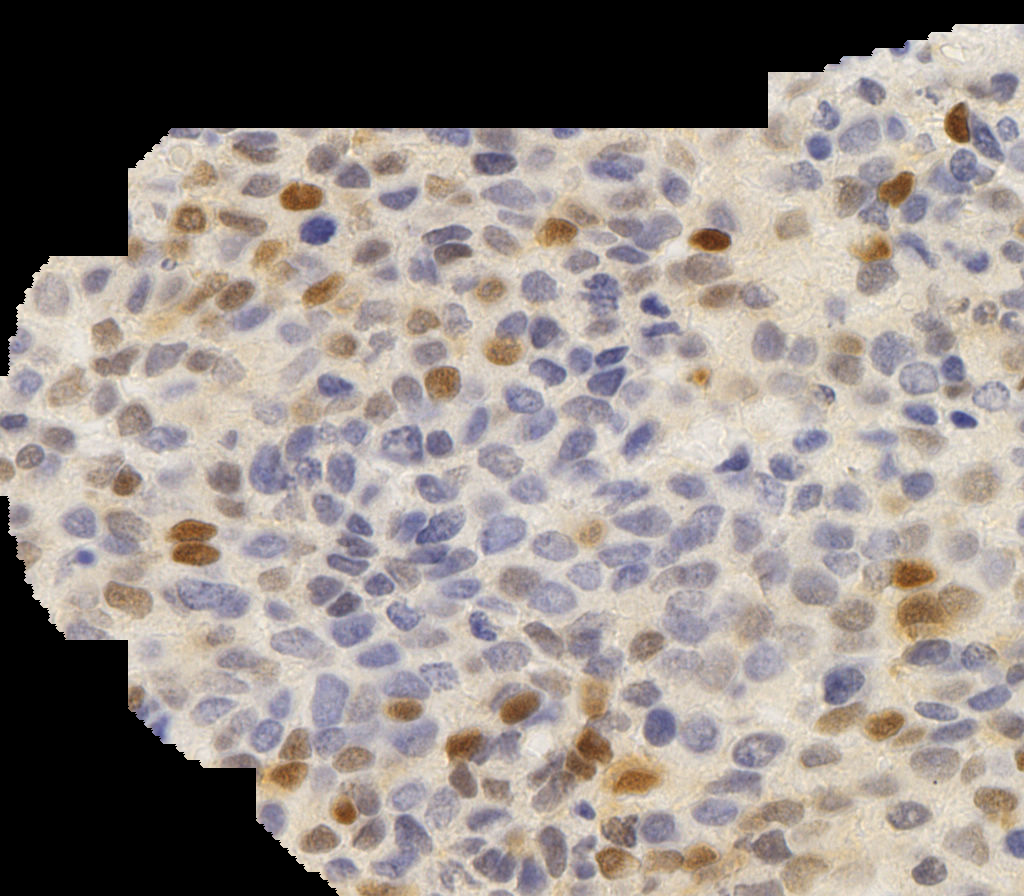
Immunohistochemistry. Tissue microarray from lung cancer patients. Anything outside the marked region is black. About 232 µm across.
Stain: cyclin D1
Tissue: tumor